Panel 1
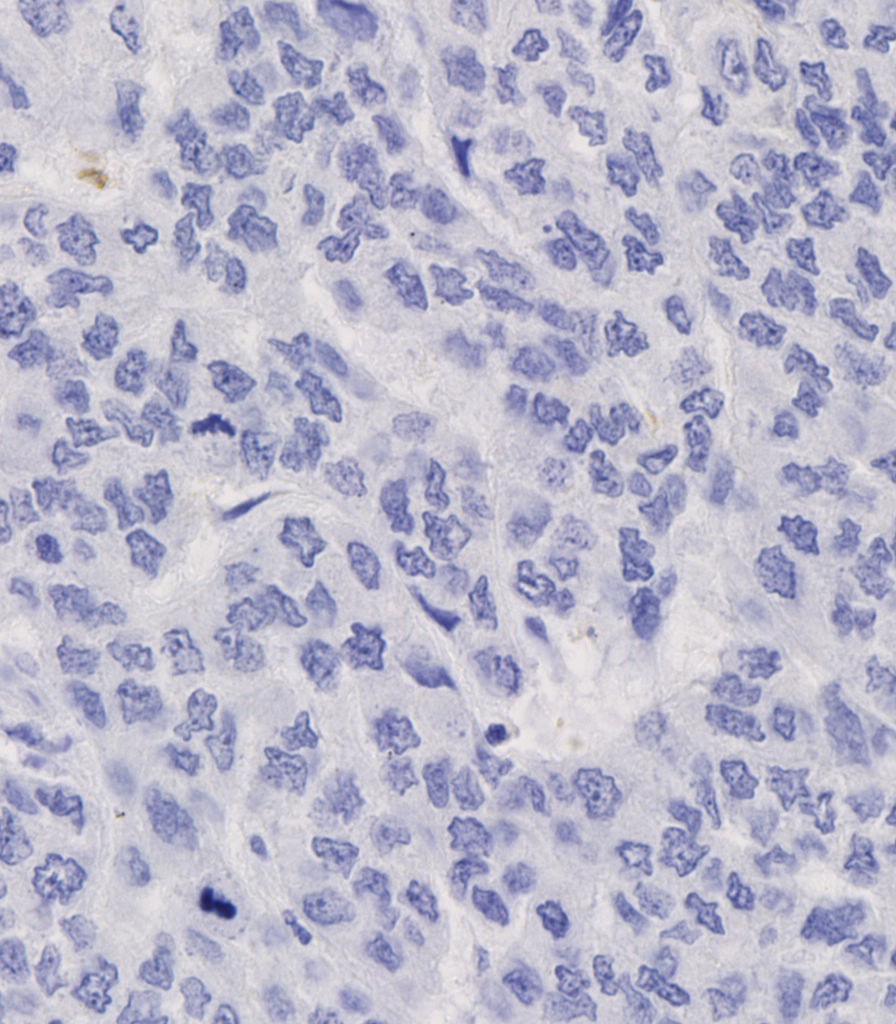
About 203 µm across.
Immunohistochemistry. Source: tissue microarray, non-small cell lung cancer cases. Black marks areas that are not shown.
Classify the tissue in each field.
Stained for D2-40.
Tumor.
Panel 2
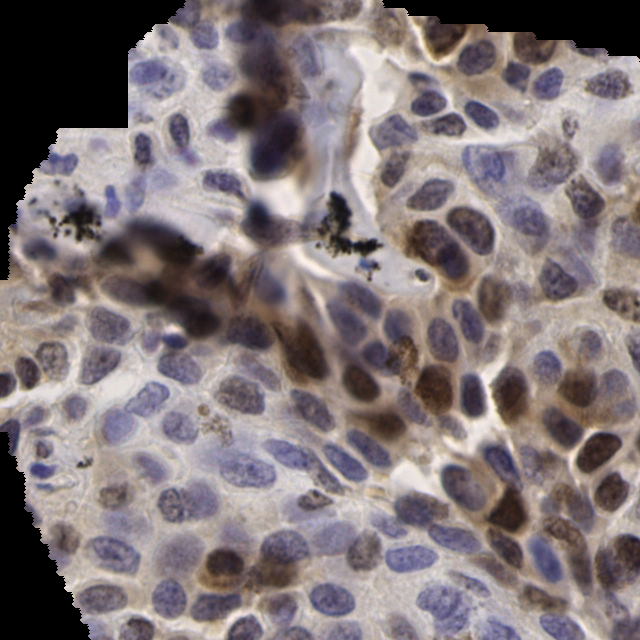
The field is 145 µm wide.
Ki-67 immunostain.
Tumor.
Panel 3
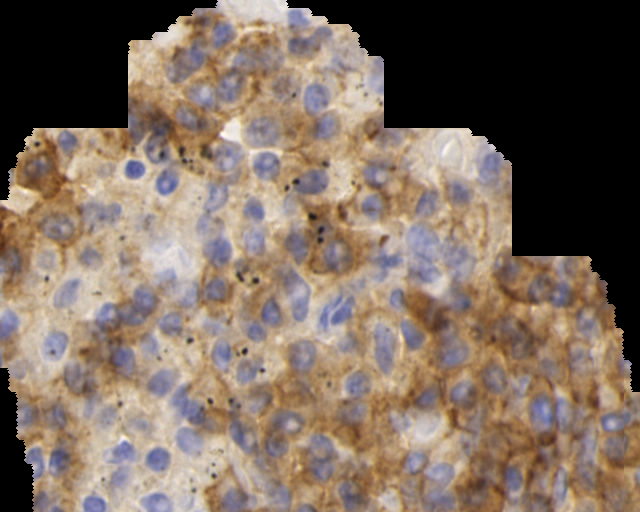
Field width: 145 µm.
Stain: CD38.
Immune cells.
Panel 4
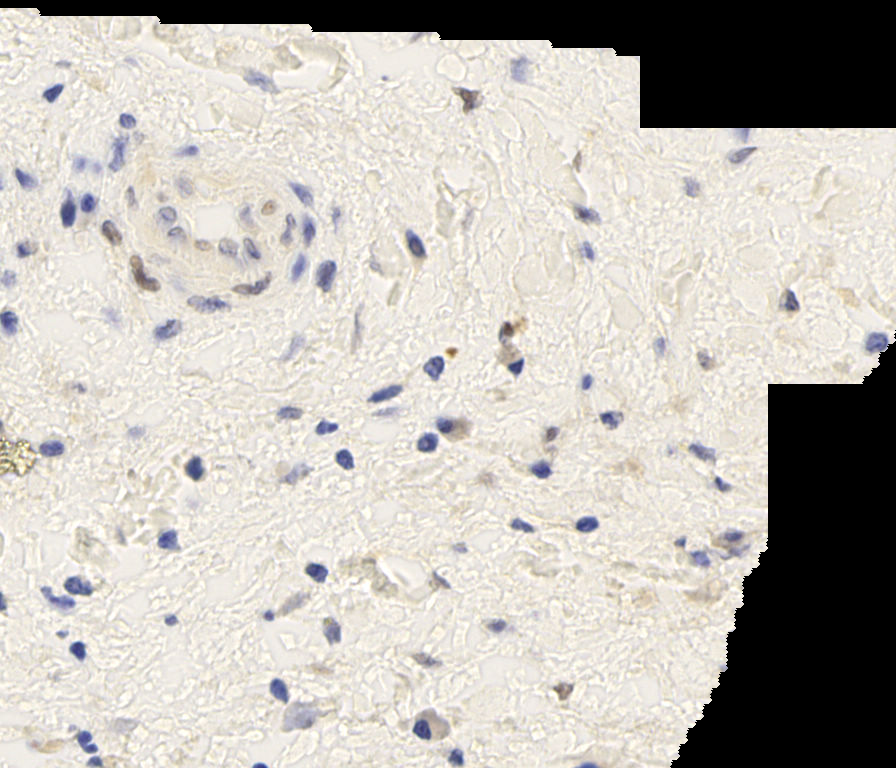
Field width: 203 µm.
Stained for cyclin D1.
Stroma.